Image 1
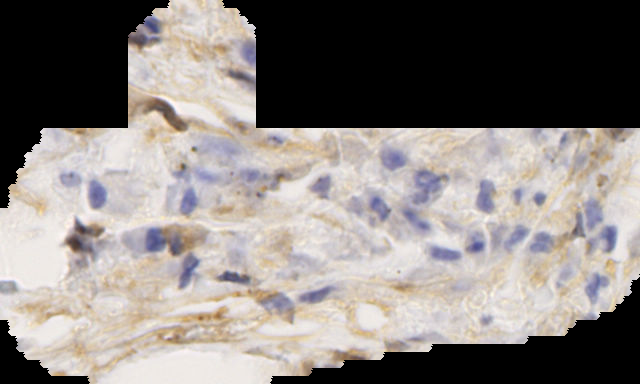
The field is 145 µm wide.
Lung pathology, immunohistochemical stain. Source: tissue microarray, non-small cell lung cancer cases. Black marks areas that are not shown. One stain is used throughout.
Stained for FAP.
The region was marked as stromal tissue.
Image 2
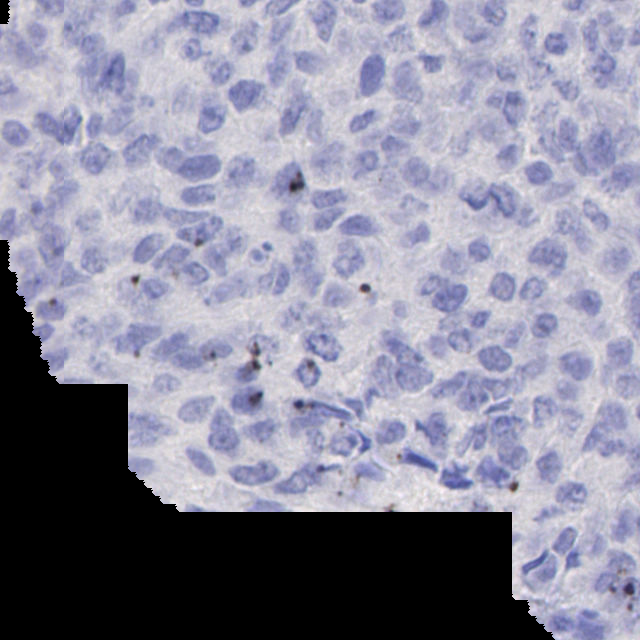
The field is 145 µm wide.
Tumor cells.
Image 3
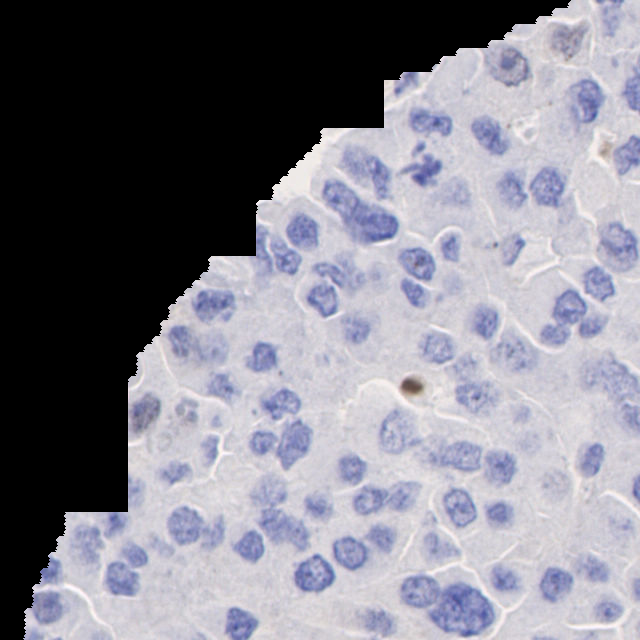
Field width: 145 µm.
This field shows tumor cells.
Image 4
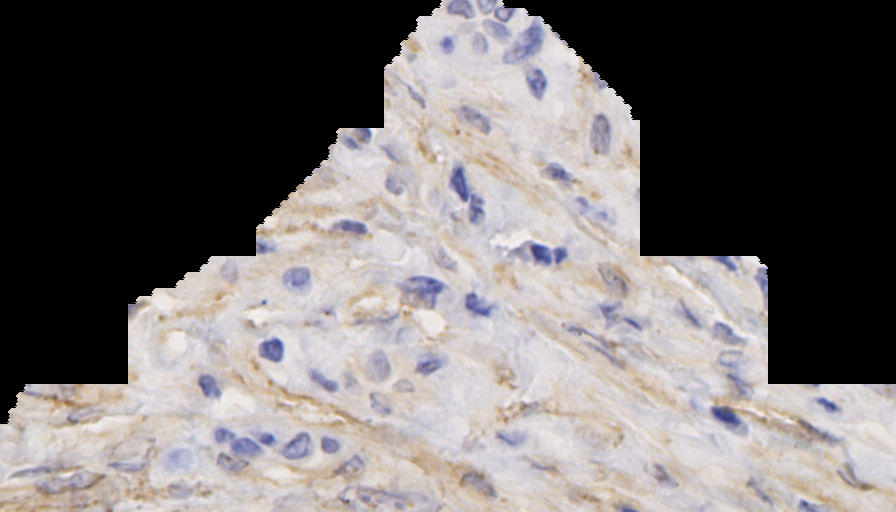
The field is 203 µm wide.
The region was marked as stromal tissue.